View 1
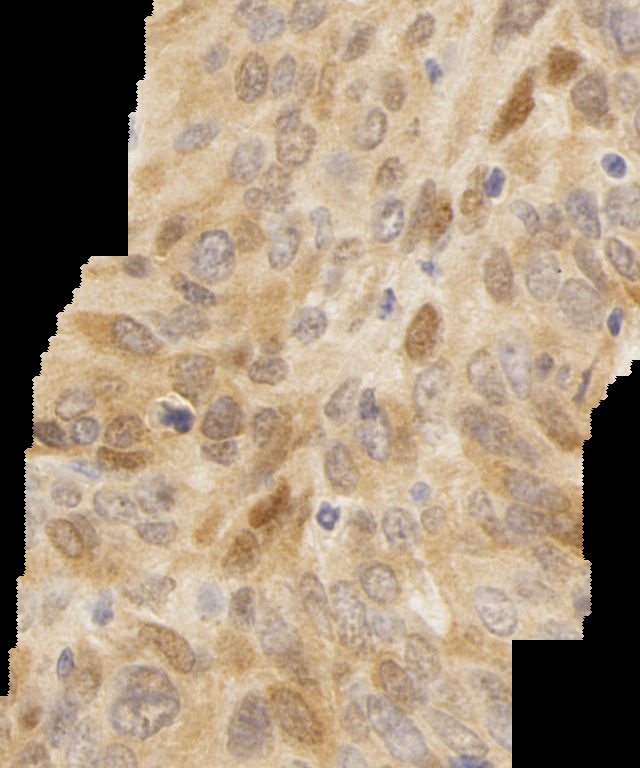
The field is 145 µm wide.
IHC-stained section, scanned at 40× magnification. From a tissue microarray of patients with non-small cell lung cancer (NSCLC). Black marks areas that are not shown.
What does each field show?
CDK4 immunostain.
Tumor tissue.
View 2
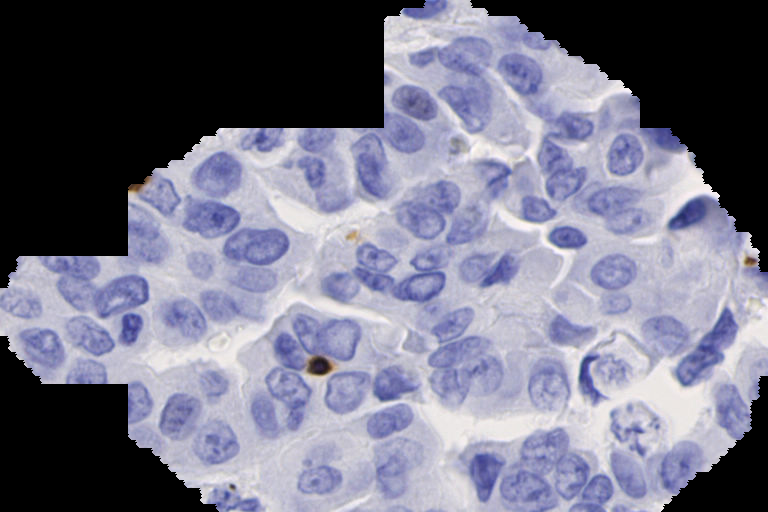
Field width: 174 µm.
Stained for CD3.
Tumor tissue.
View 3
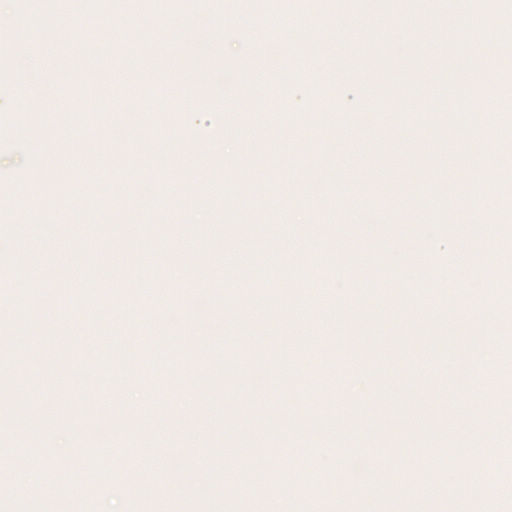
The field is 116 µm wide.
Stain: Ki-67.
Background.
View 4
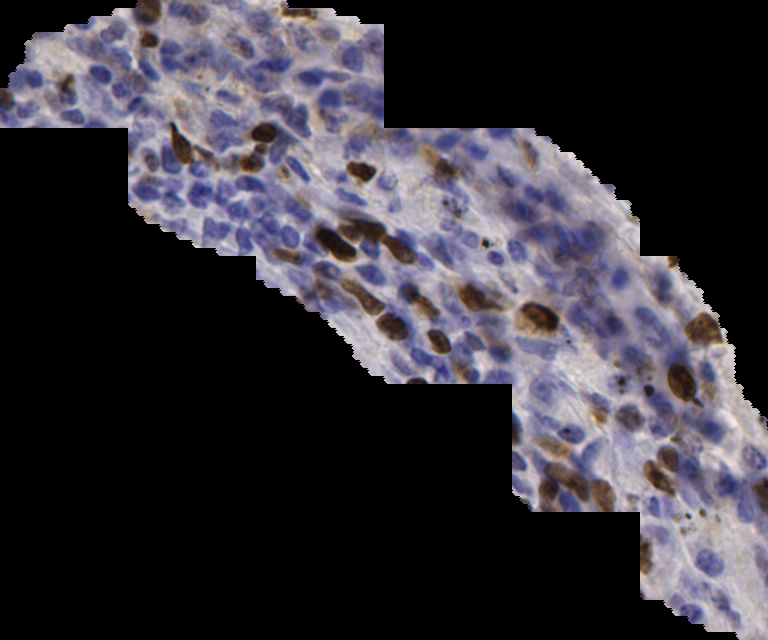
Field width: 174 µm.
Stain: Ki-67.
Immune cells.